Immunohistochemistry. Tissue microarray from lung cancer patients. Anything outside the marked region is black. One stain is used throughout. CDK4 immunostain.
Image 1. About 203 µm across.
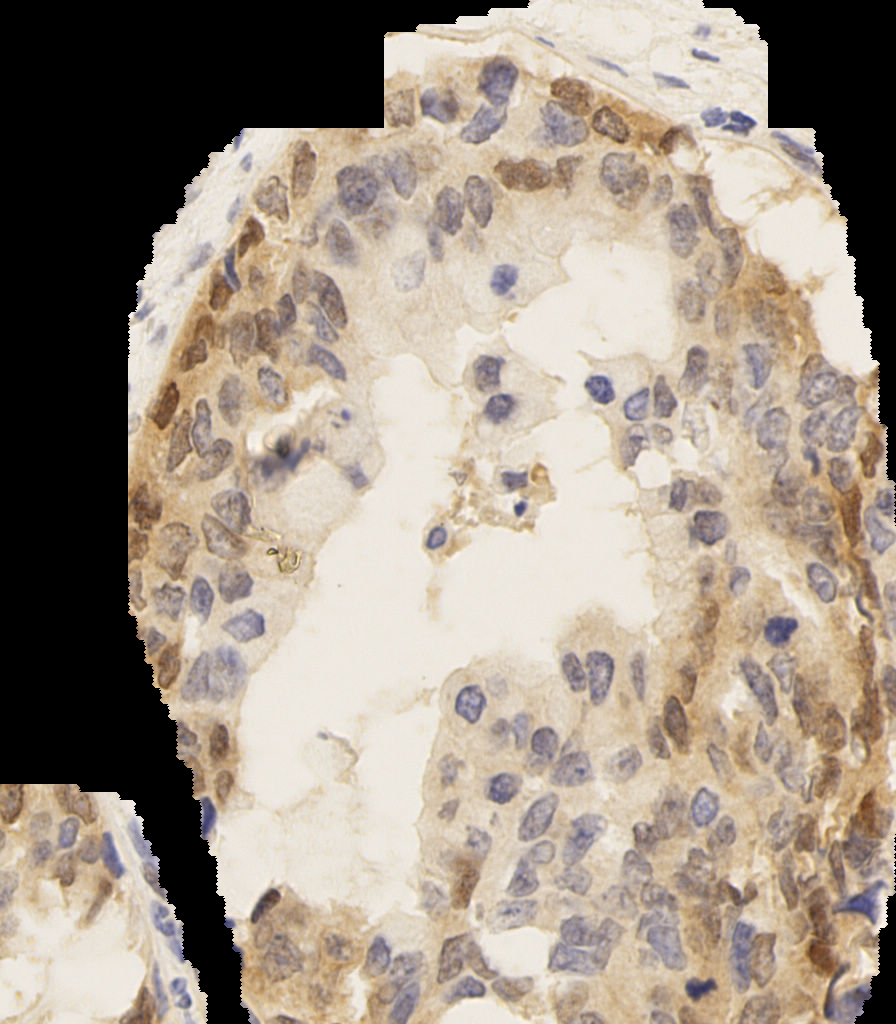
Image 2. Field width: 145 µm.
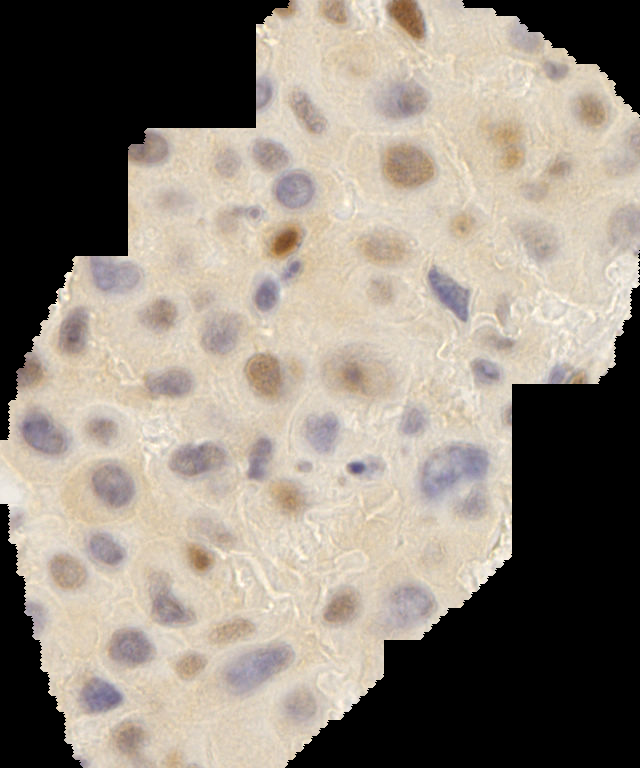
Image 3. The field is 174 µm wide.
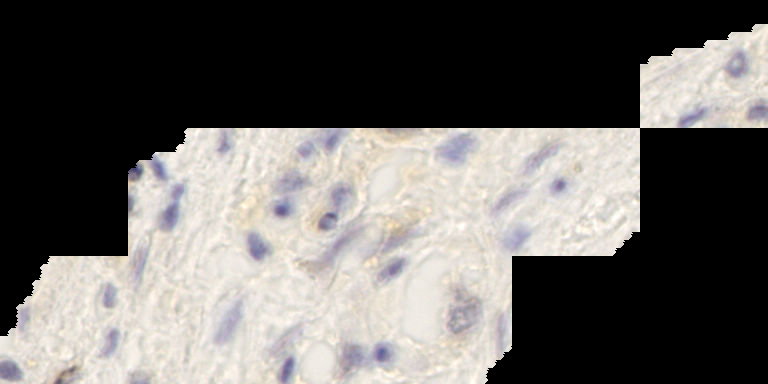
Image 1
The field consists mainly of tumor.
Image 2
Tissue type: tumor.
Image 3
Tissue type: stroma.